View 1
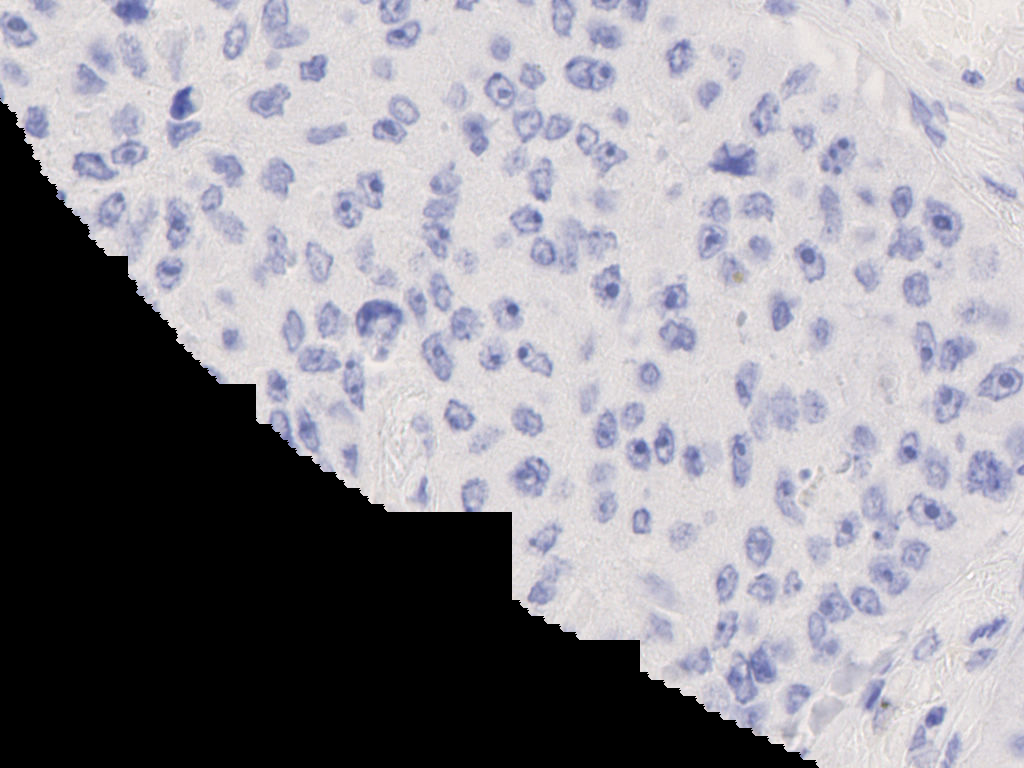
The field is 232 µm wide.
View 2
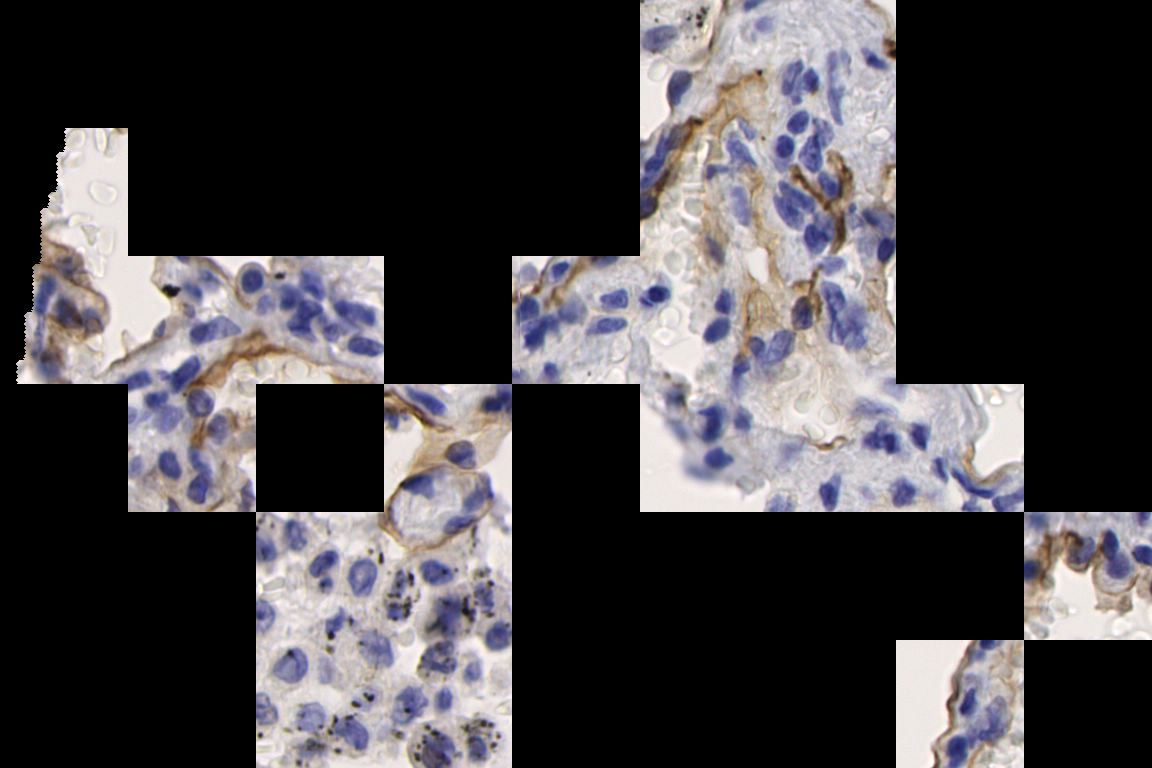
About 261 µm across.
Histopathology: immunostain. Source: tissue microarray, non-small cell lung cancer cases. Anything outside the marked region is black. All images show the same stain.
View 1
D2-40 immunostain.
The field consists mainly of tumor.
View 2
Alveolar tissue.